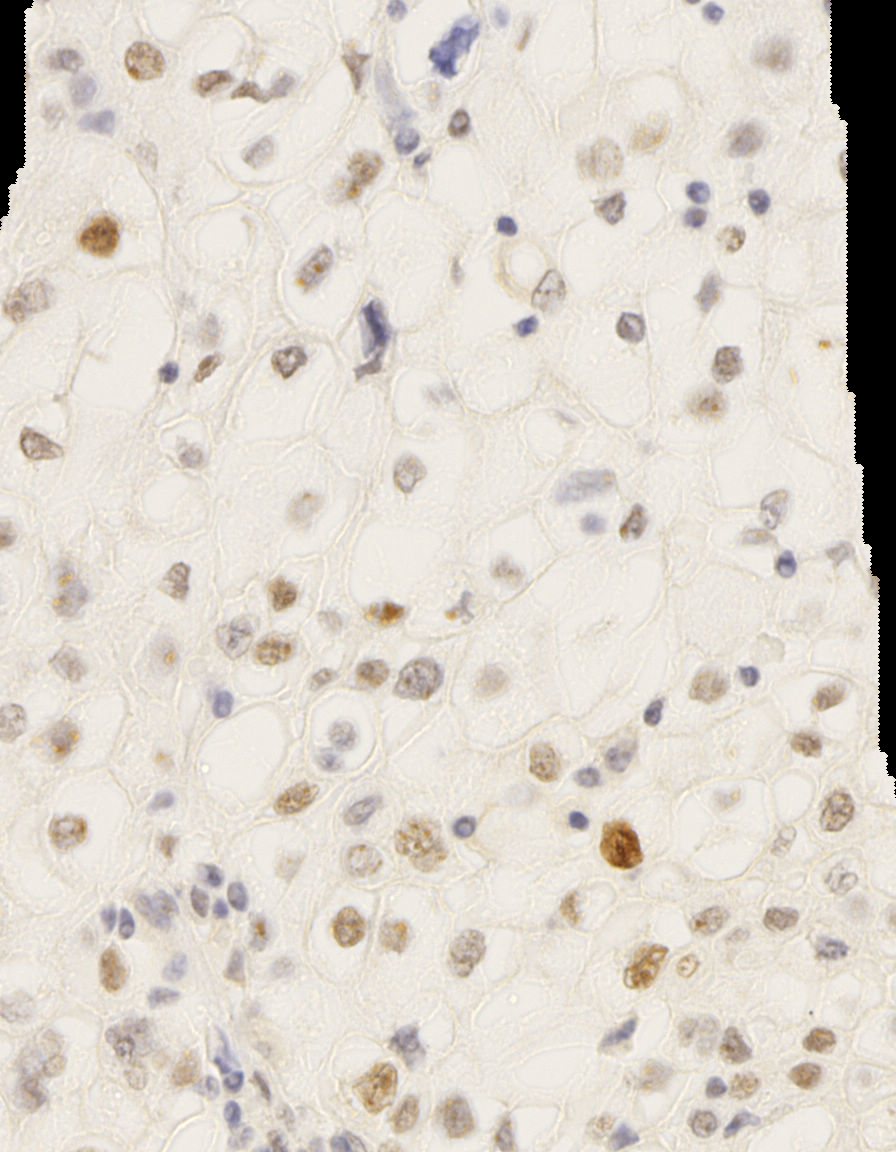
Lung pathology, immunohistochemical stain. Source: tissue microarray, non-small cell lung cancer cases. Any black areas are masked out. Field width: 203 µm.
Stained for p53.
Tumor cells.